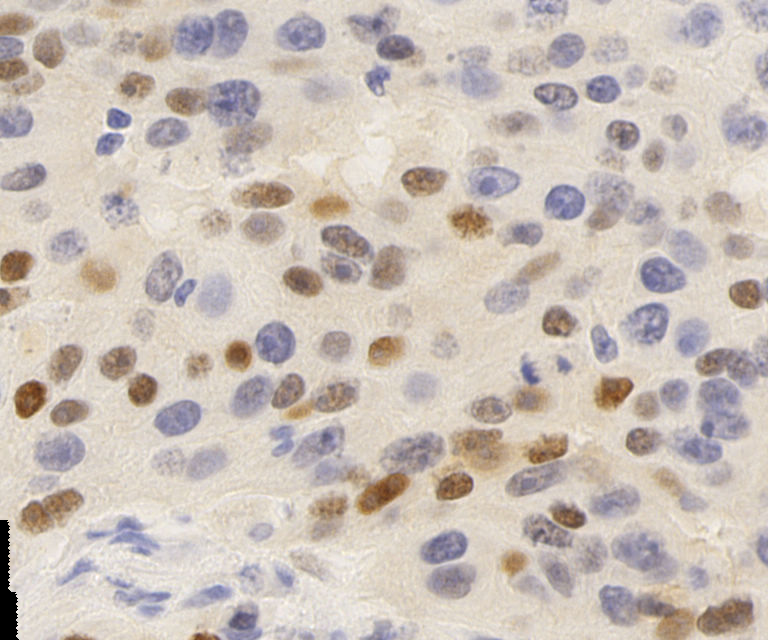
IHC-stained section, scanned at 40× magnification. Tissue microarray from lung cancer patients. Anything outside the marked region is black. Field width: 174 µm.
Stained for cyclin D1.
{"tissue": "tumor"}